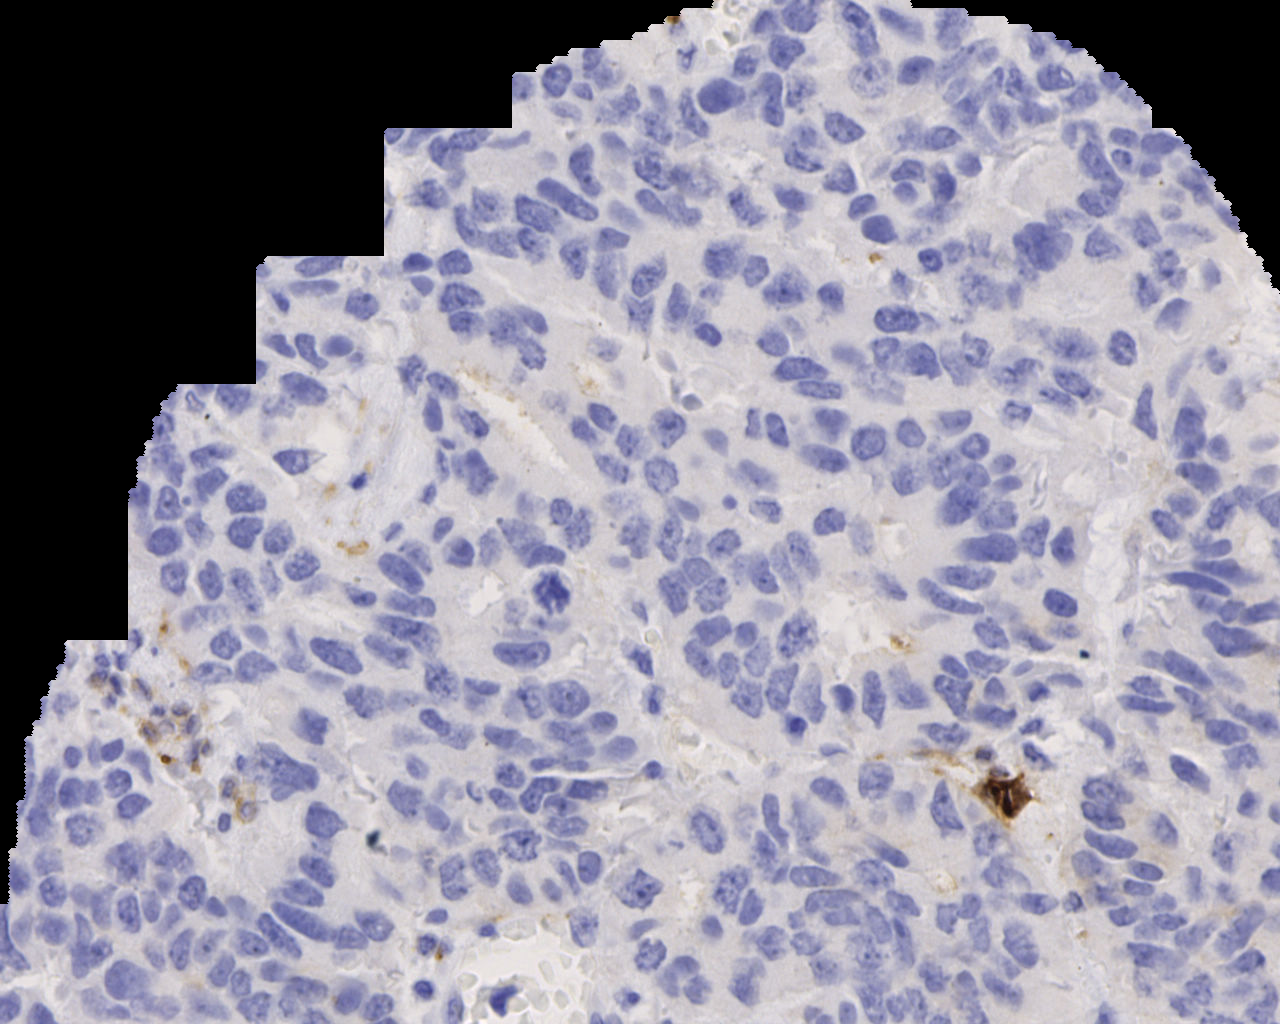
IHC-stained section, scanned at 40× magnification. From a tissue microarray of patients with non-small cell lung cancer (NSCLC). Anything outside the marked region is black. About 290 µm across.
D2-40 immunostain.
{"tissue": "tumor"}